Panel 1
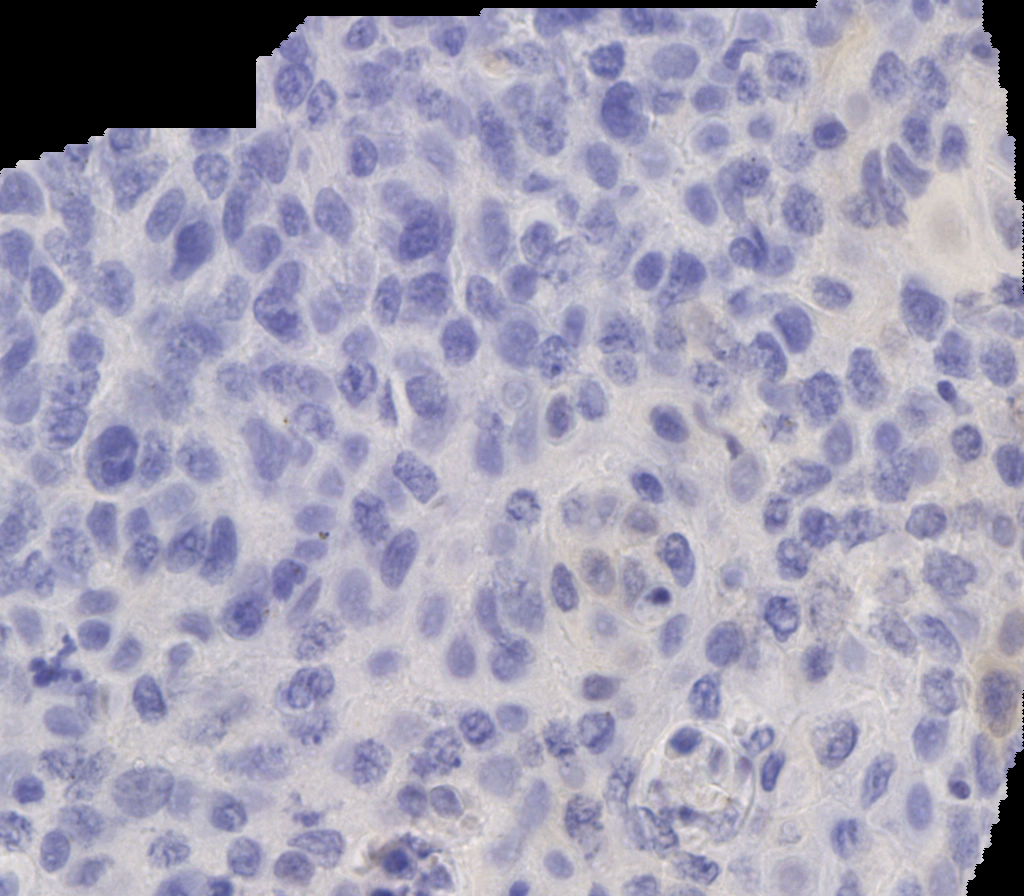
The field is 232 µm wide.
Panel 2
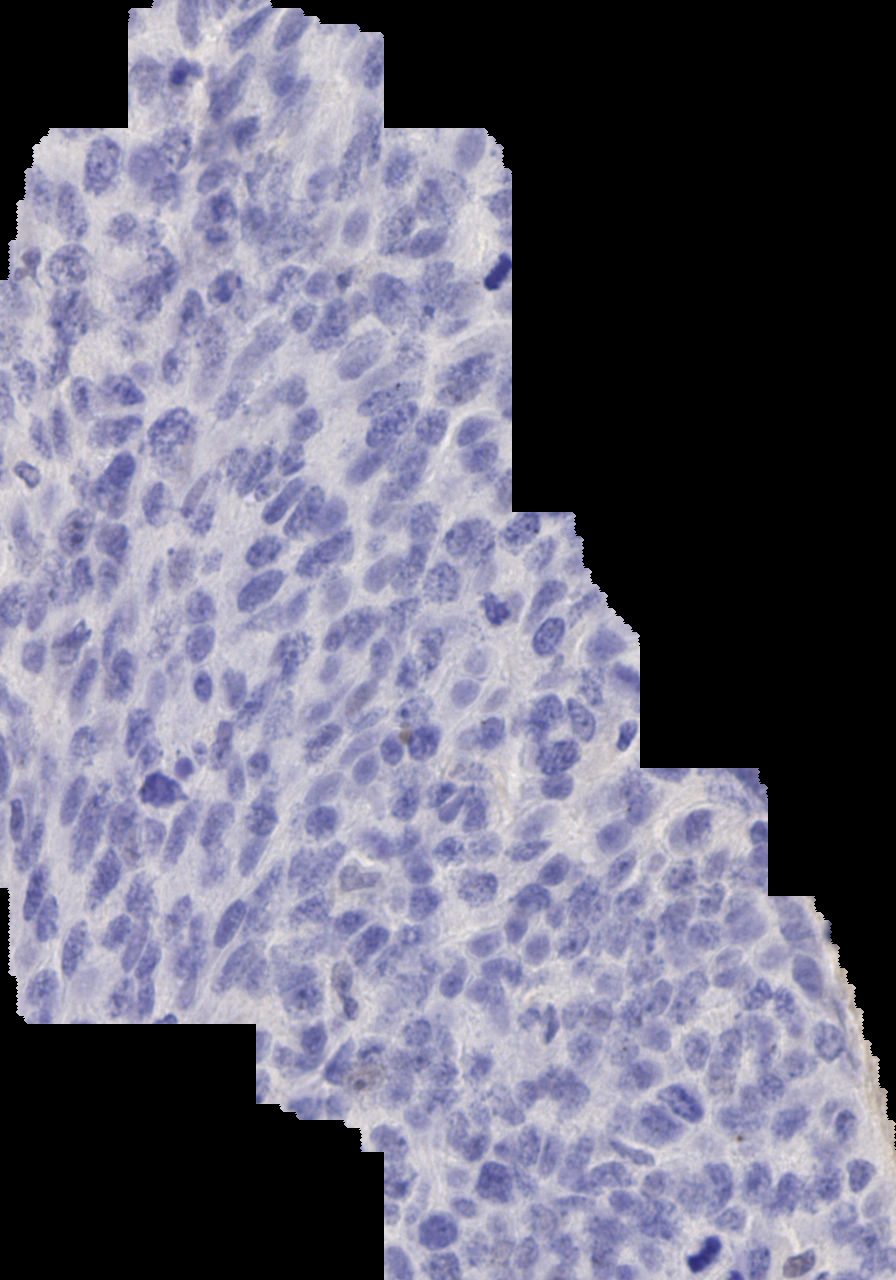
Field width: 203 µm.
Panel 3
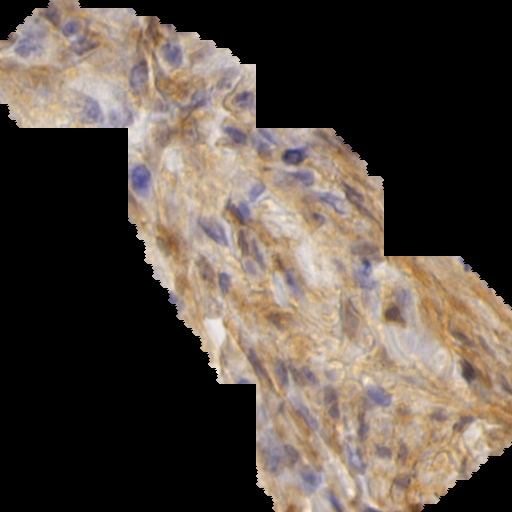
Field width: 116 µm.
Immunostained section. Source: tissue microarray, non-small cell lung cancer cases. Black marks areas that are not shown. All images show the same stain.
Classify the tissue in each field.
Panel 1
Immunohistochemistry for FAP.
Tumor tissue.
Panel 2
Tumor tissue.
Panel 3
Stromal tissue.